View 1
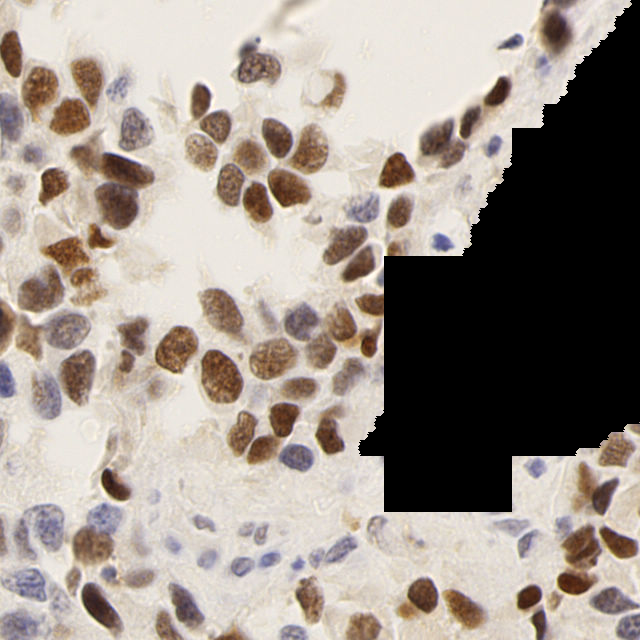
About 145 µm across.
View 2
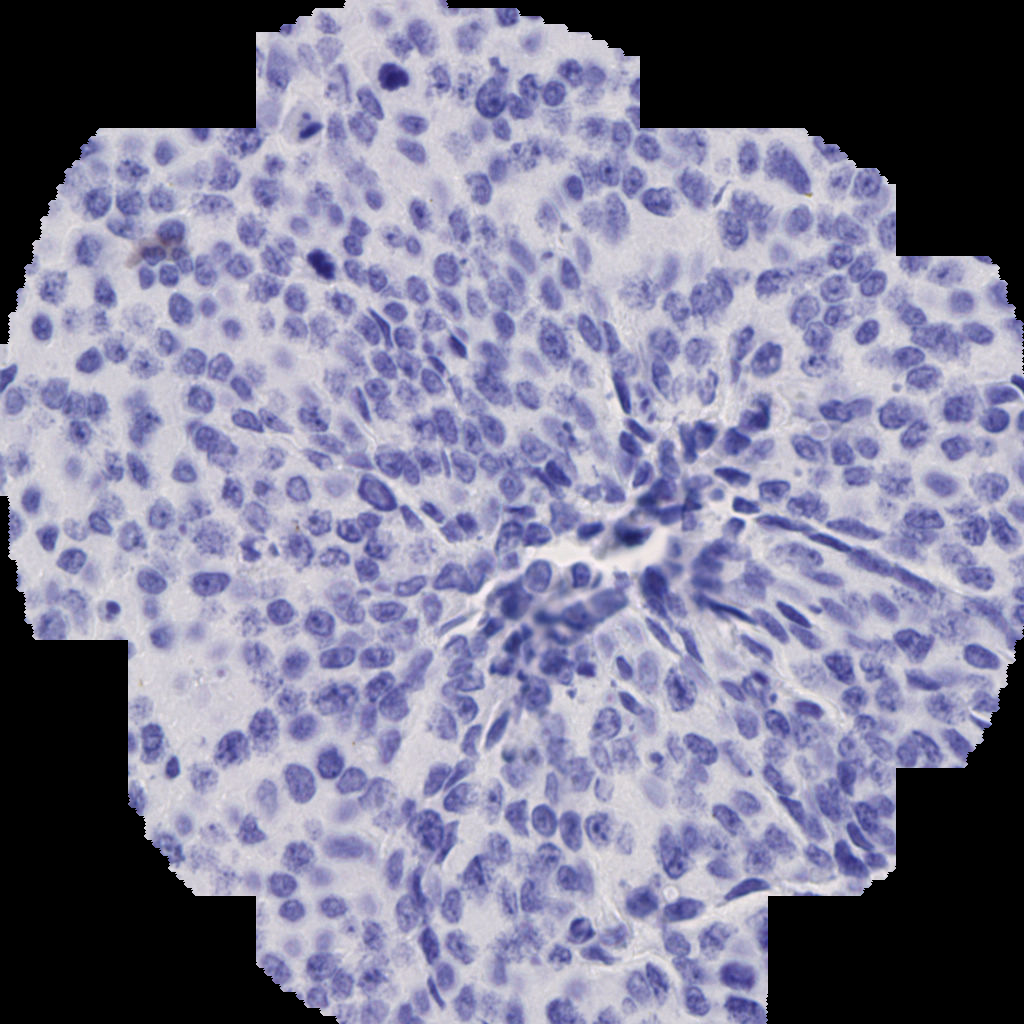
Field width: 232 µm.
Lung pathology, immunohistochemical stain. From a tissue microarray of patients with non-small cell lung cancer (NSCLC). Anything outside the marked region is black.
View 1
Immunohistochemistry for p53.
{"tissue": "tumor"}
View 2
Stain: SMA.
{"tissue": "tumor"}